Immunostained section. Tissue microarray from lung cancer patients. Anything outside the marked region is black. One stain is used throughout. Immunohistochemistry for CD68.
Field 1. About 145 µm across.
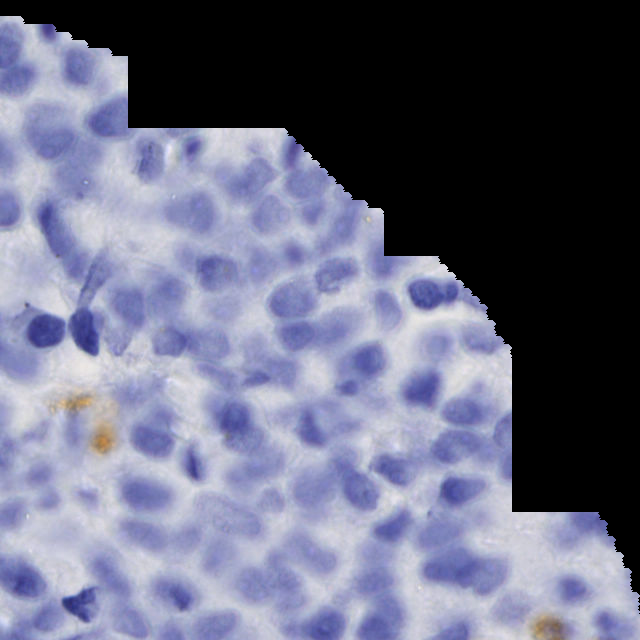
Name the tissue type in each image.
Tumor tissue.
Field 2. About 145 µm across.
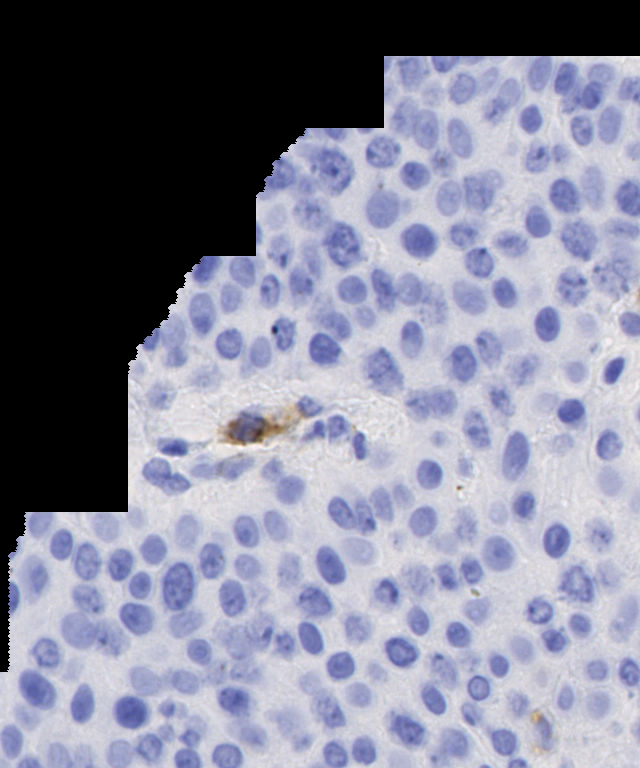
Tumor tissue.
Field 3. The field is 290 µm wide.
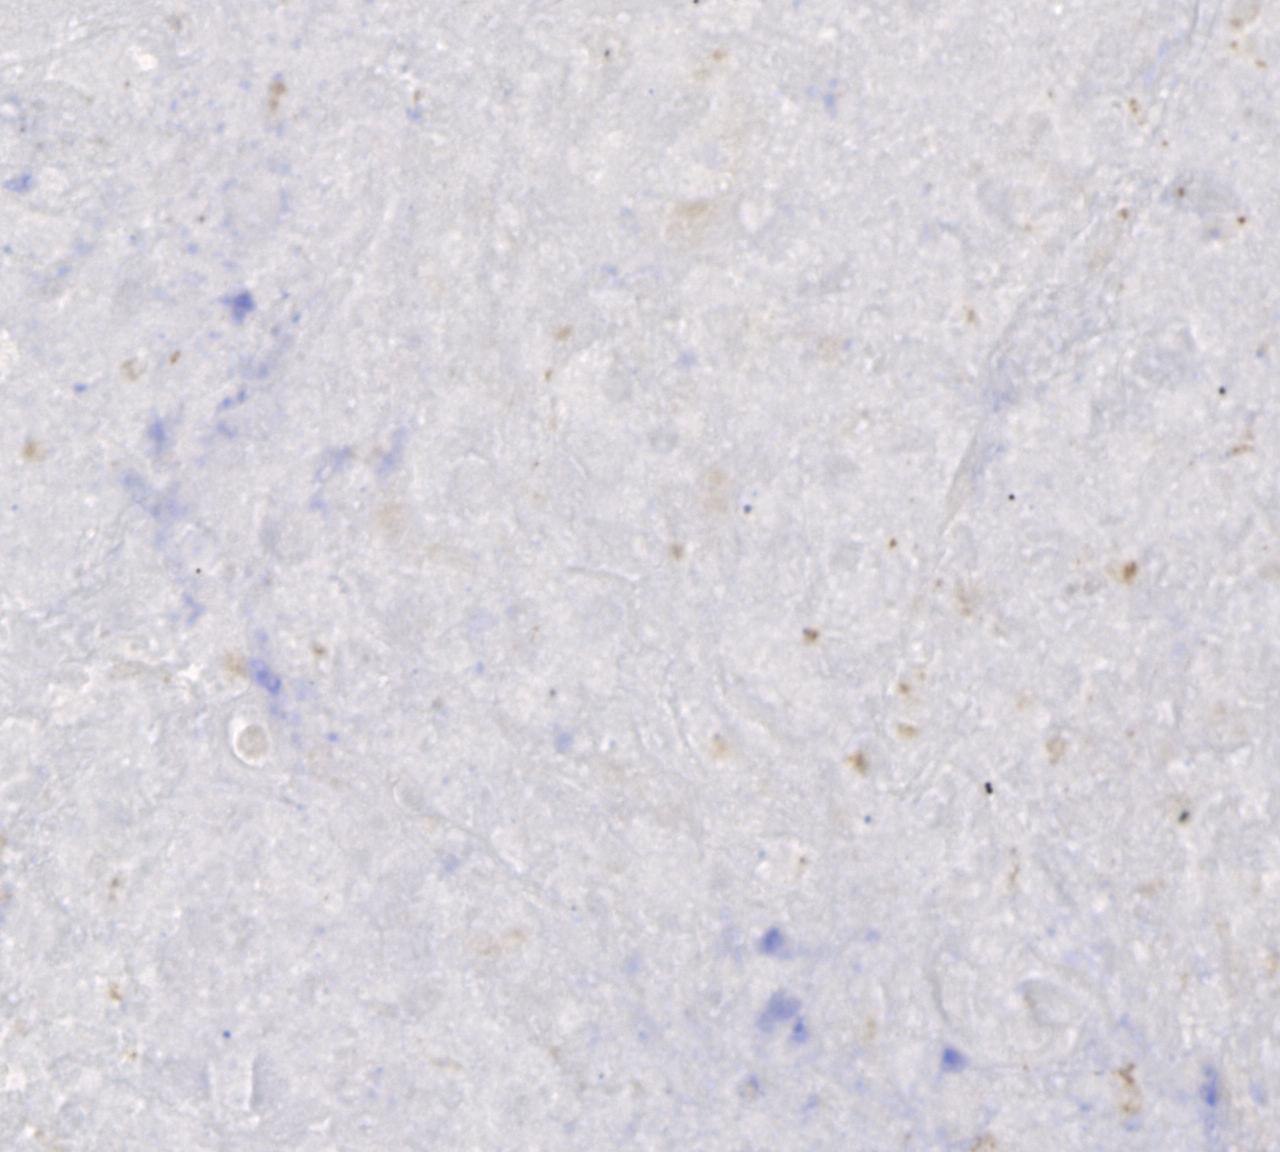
Necrotic tissue.